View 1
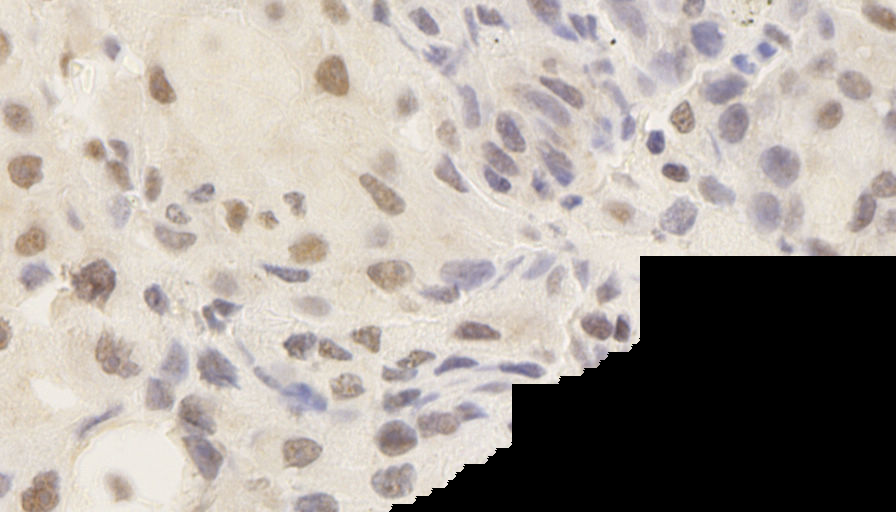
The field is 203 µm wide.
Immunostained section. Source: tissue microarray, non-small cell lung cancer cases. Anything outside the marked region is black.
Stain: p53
Tissue: tumor
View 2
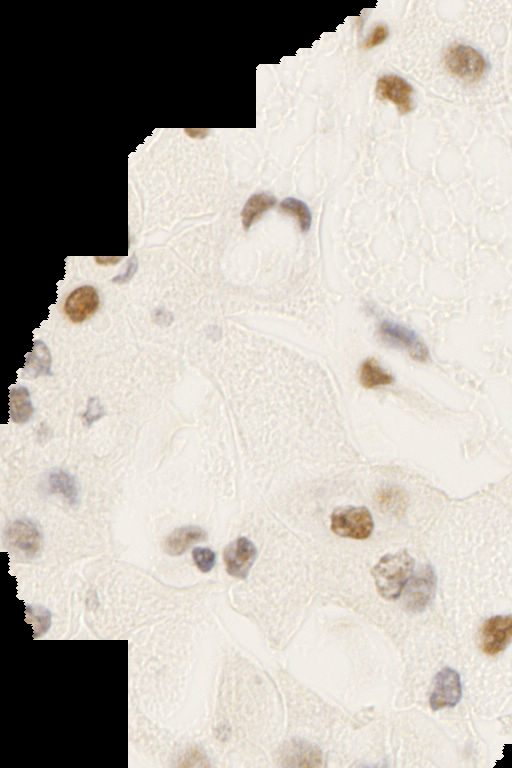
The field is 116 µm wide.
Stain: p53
Tissue: tumor
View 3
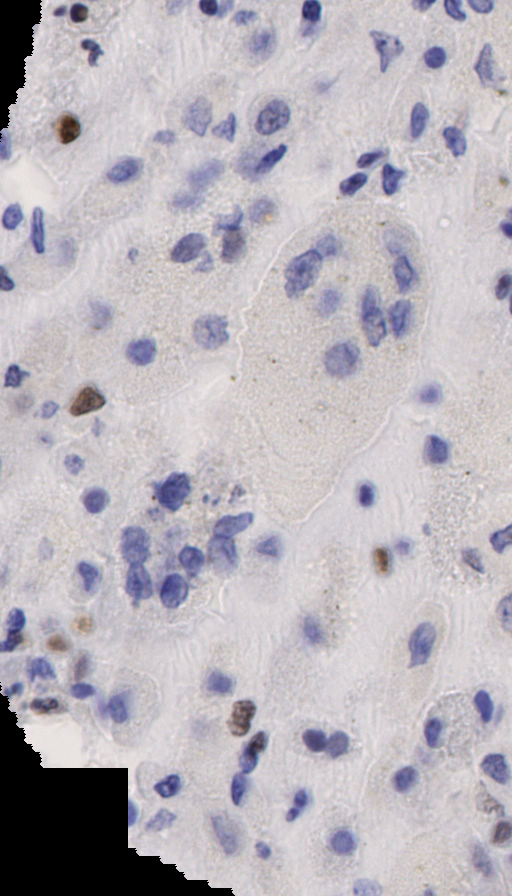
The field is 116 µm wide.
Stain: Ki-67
Tissue: stroma